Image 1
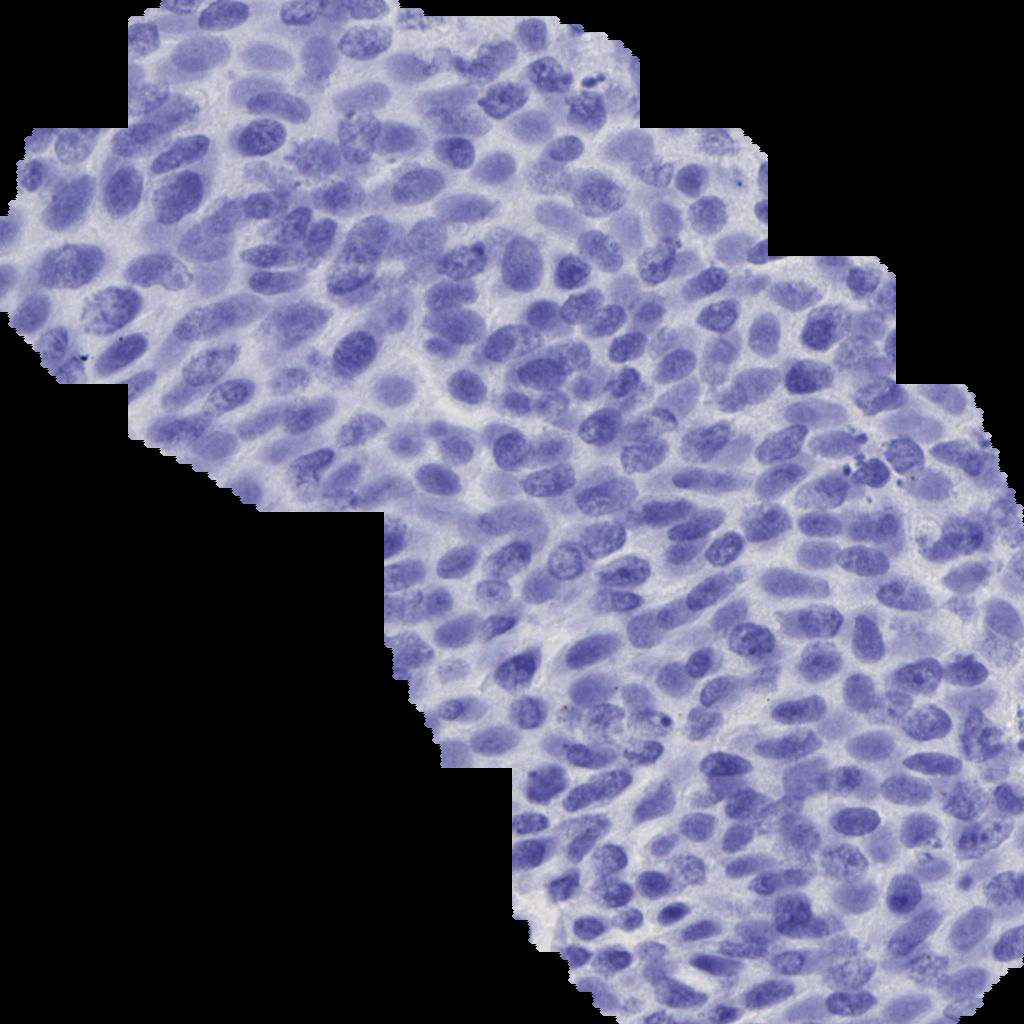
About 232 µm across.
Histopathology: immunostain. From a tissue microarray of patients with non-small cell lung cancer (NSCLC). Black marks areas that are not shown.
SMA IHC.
Predominantly tumor cells.
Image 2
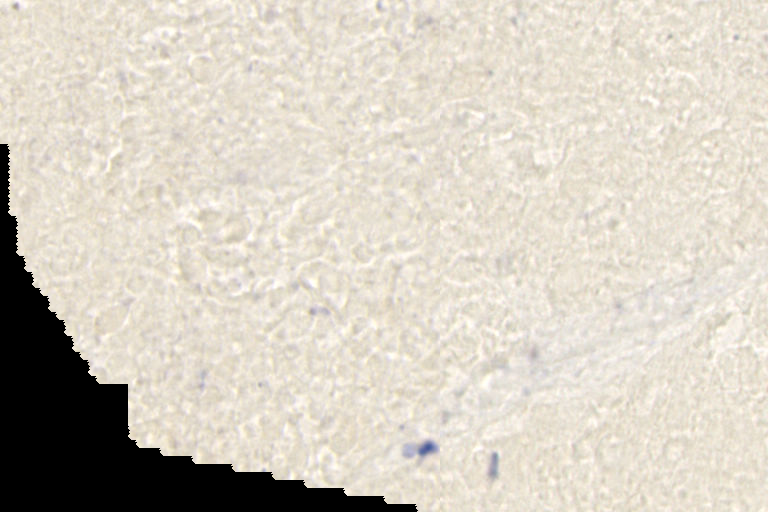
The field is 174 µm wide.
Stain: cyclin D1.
Tissue type: necrosis.
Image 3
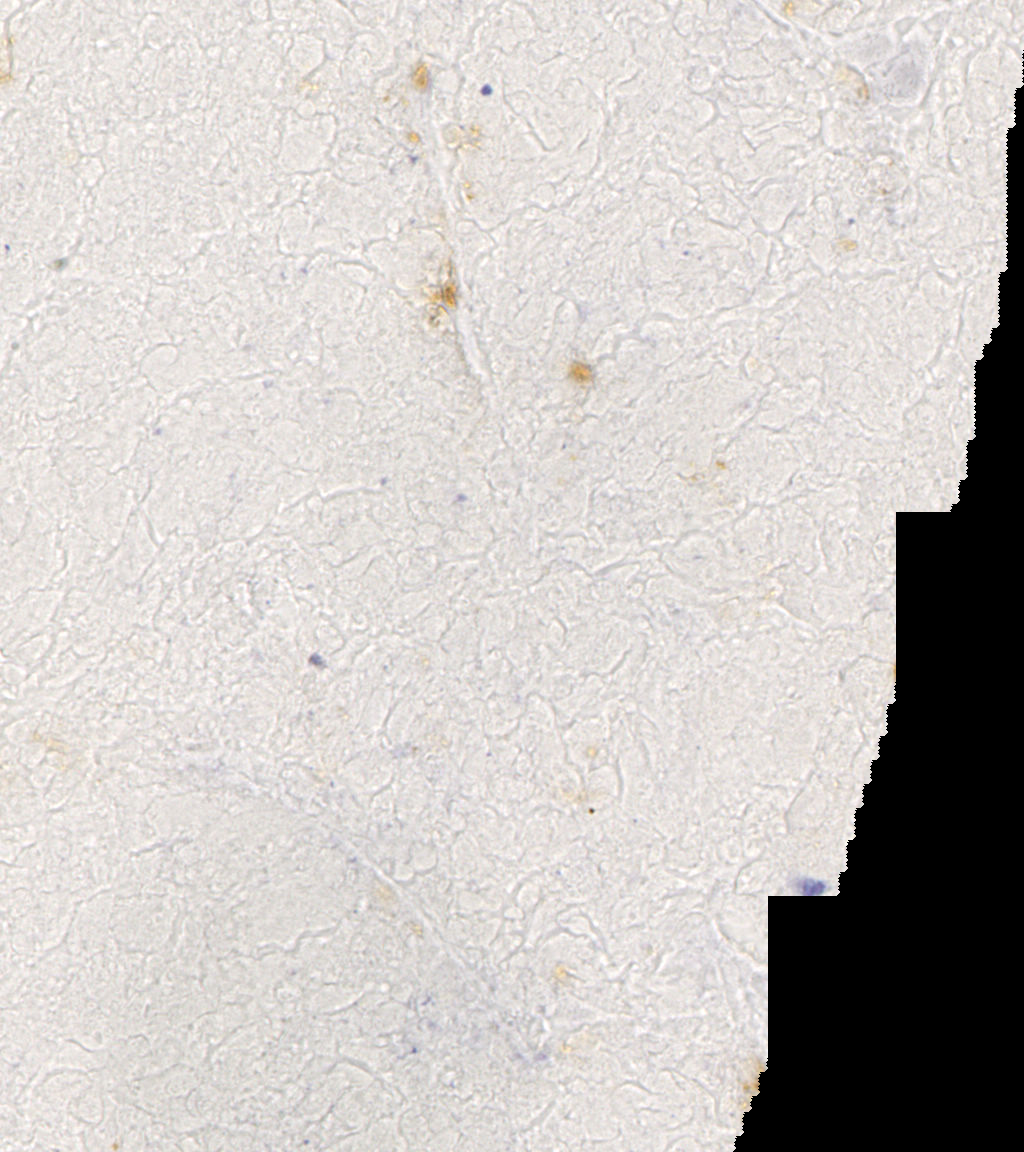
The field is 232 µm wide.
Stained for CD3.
Tissue type: necrosis.